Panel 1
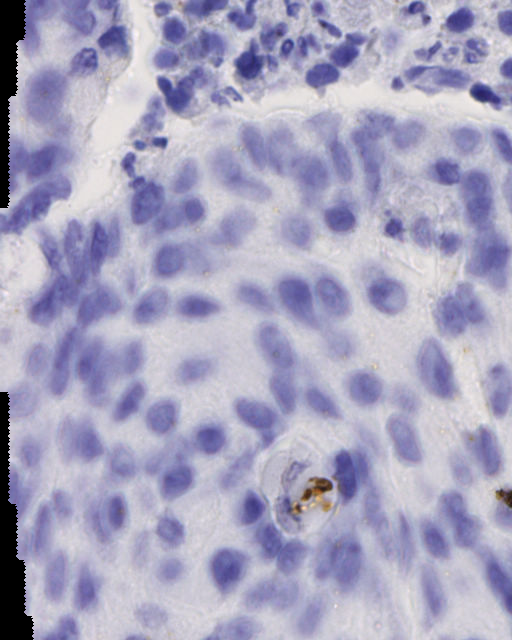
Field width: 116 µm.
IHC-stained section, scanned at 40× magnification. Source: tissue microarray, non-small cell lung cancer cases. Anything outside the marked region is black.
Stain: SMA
Tissue: tumor
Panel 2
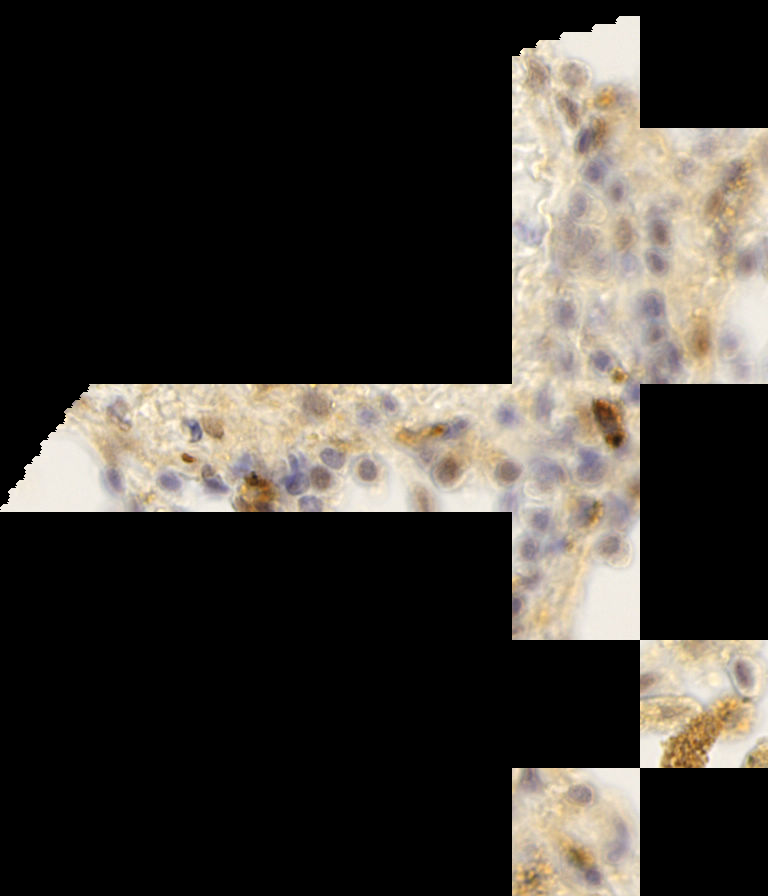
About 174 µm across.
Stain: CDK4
Tissue: alveoli